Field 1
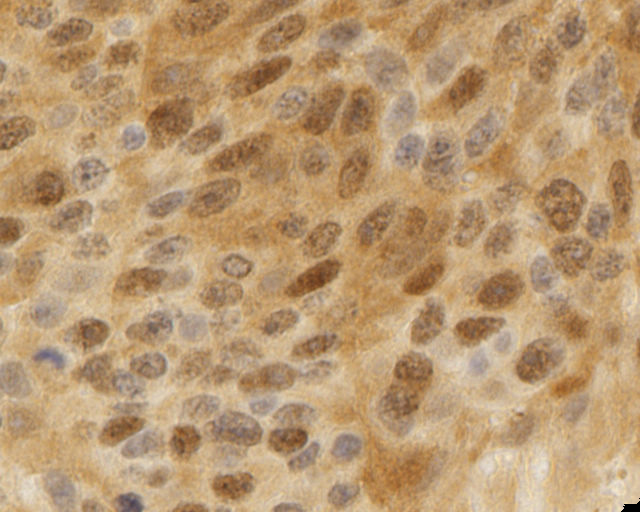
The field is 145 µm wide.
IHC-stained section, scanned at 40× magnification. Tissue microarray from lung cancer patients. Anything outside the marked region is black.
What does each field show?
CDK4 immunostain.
Tumor cells.
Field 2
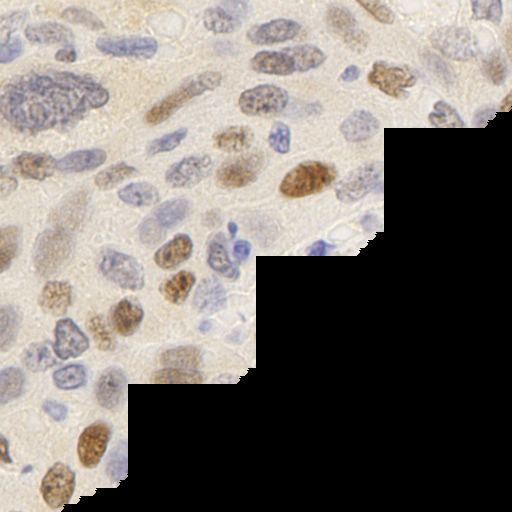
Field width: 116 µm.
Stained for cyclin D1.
Tumor cells.
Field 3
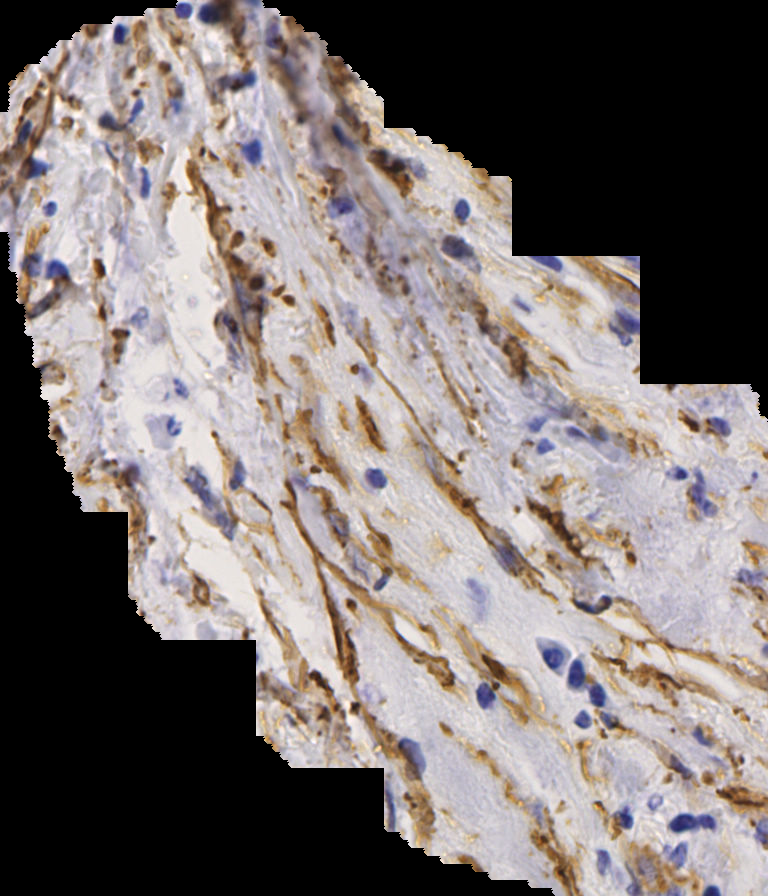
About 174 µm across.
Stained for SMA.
Stroma.
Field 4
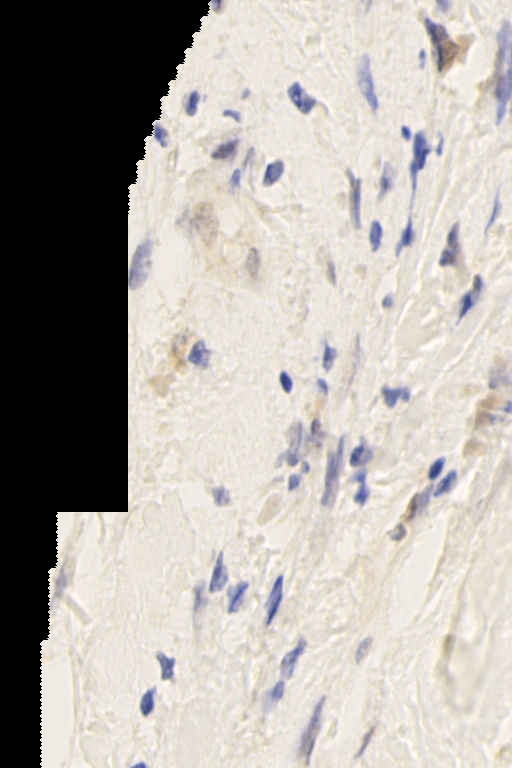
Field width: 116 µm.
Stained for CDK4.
Stroma.